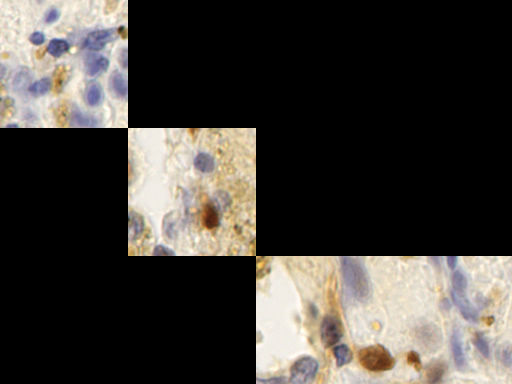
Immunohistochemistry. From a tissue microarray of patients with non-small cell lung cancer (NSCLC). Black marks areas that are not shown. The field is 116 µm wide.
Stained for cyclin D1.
{"tissue": "alveoli"}